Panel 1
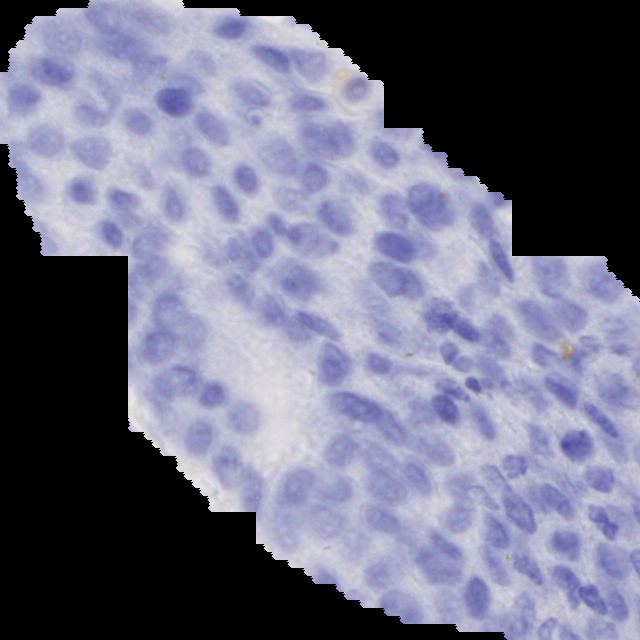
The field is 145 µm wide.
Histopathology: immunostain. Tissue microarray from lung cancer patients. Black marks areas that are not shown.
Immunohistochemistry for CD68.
{"tissue": "tumor"}
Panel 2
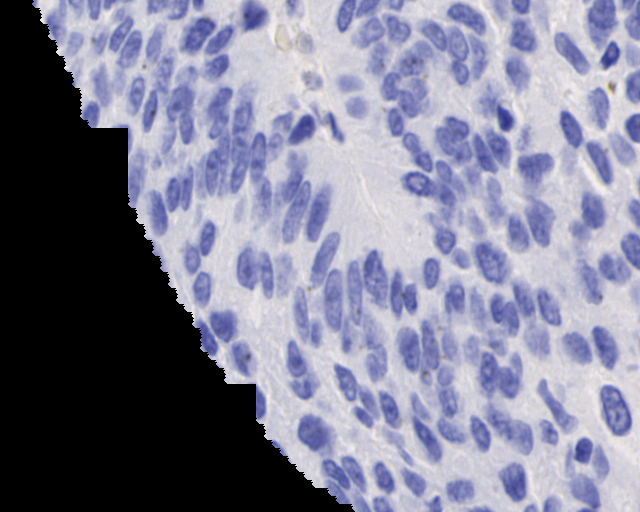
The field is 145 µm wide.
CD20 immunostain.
{"tissue": "tumor"}
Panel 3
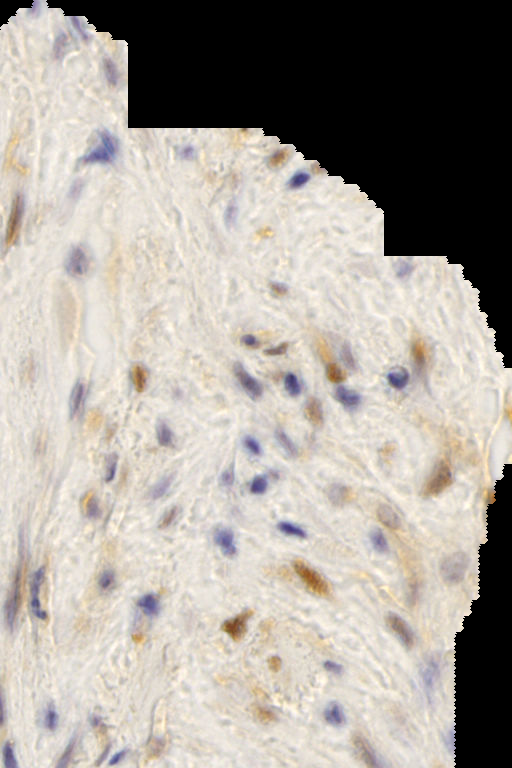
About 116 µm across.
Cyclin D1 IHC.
{"tissue": "stroma"}
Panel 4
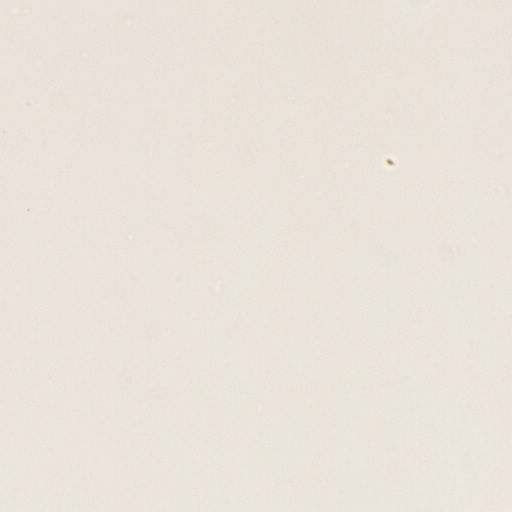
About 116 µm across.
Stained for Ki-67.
{"tissue": "background"}